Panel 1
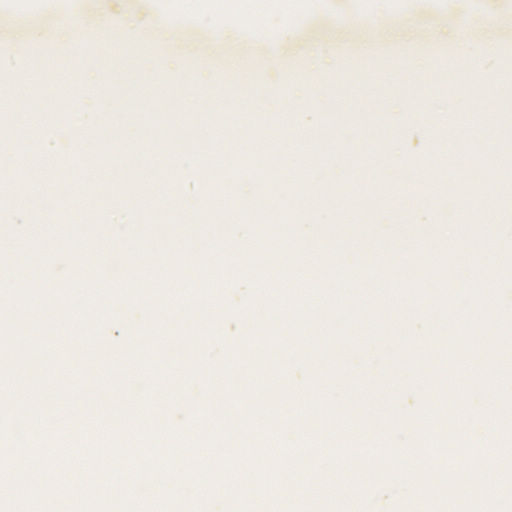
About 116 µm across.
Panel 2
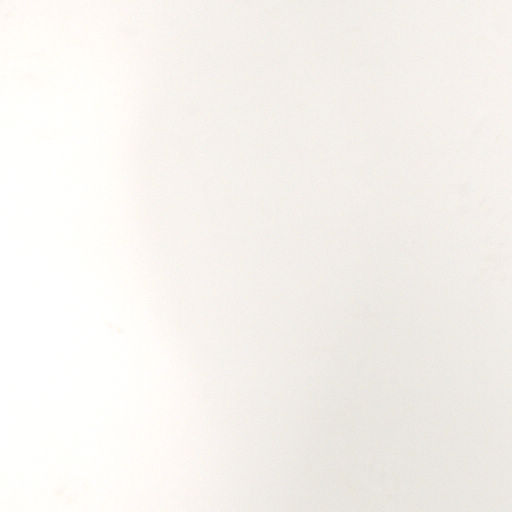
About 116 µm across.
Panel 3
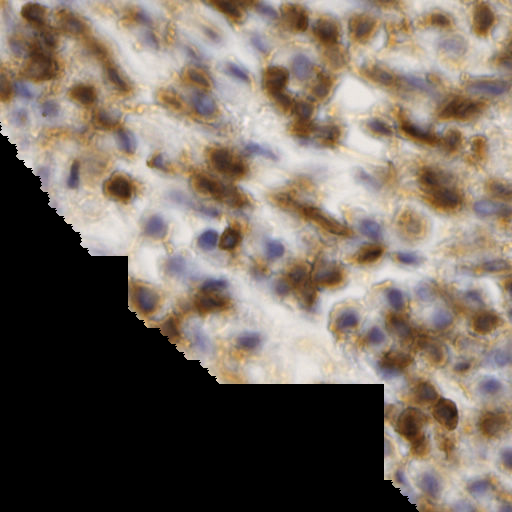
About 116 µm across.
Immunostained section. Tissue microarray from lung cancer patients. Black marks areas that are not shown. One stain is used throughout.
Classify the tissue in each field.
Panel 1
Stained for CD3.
Background.
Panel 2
Background.
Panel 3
Immune cells.